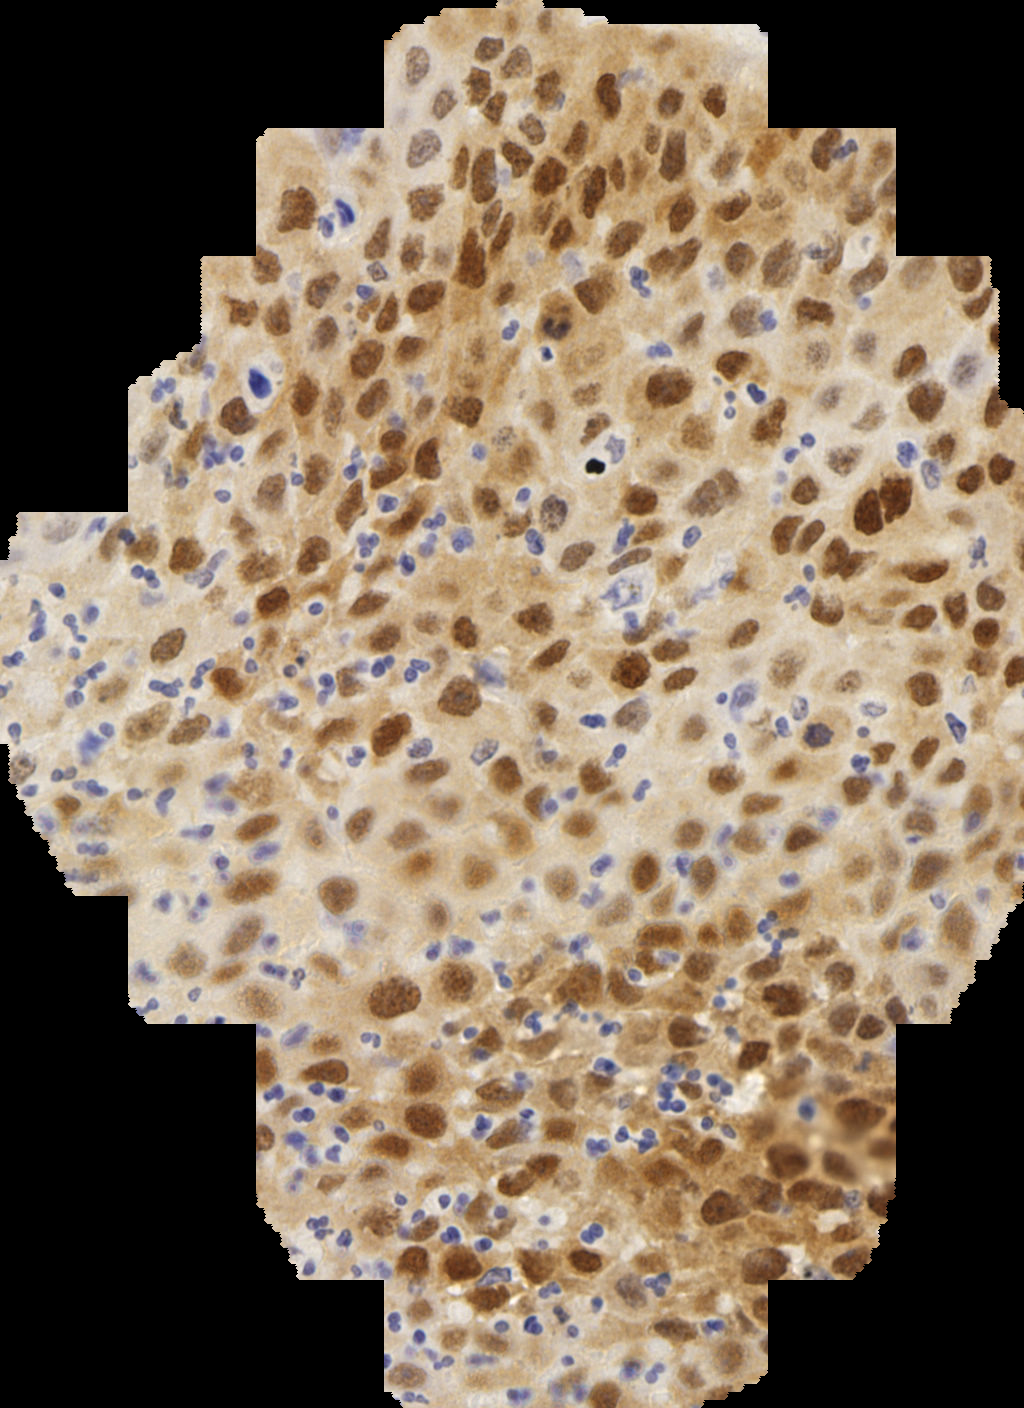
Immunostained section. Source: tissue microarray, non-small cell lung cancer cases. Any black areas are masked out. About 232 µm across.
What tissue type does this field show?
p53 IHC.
Tumor cells.